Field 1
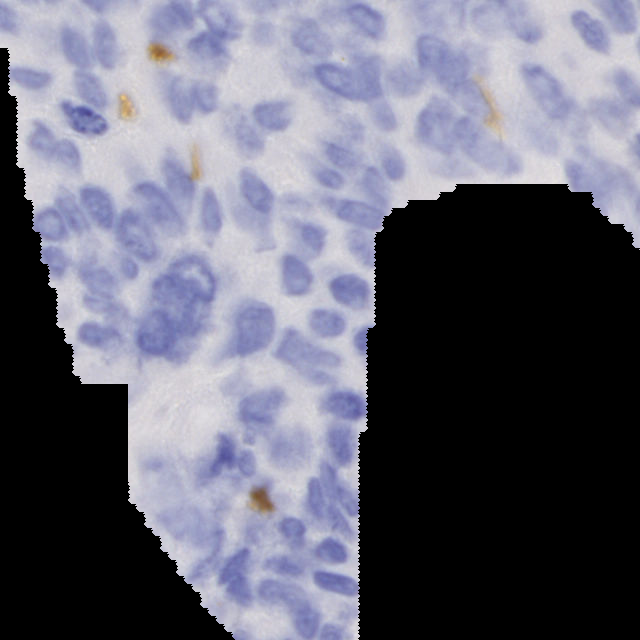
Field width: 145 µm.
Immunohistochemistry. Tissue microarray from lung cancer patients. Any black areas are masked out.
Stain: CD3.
{"tissue": "tumor"}
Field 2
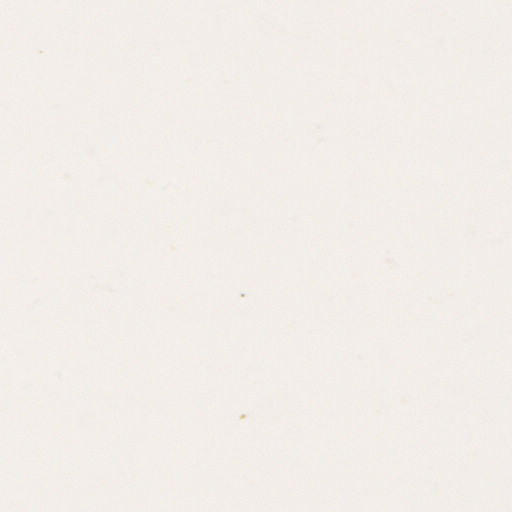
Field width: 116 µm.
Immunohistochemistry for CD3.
{"tissue": "background"}
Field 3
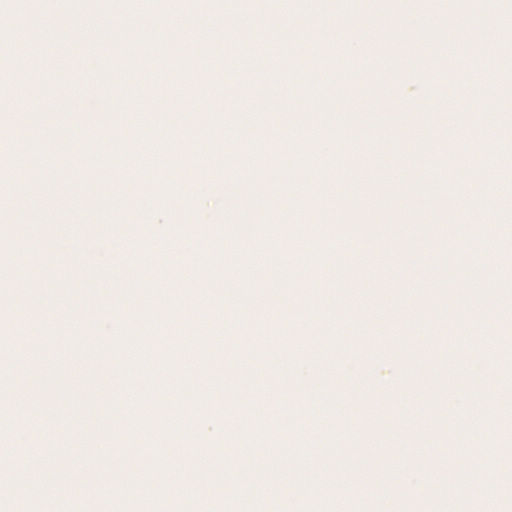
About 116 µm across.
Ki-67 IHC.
{"tissue": "background"}